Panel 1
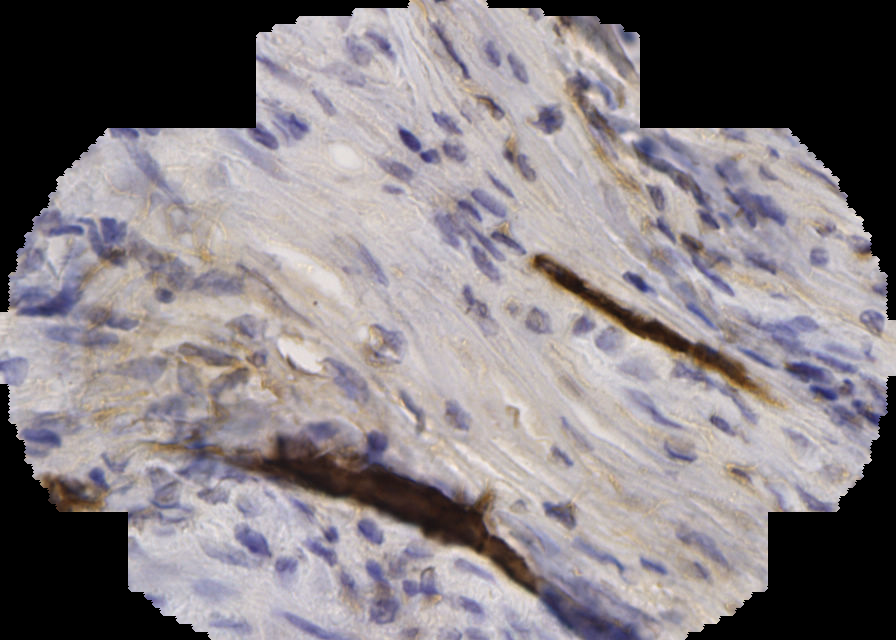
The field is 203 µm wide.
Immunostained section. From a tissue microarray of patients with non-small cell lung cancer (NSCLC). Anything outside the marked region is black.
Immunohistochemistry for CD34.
{"tissue": "stroma"}
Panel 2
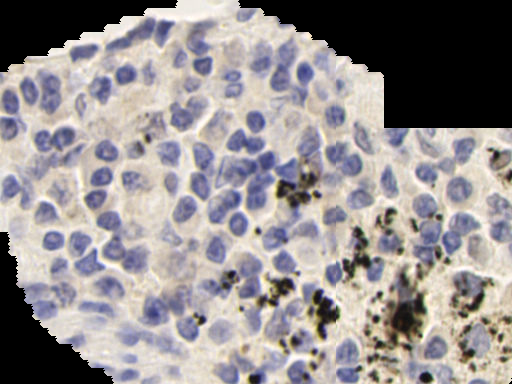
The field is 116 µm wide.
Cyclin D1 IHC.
{"tissue": "immune cells"}